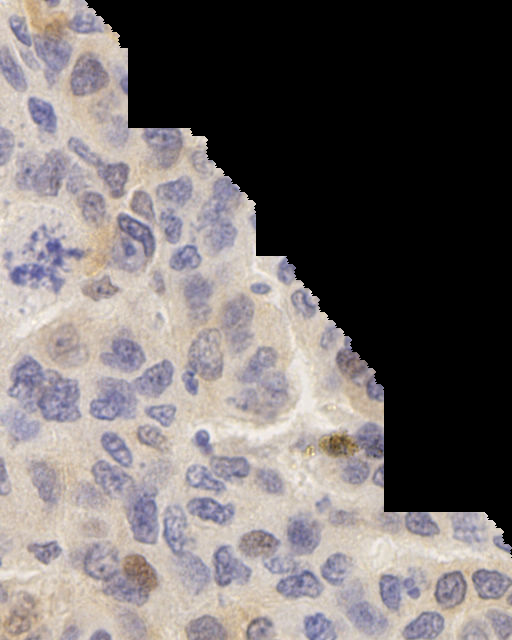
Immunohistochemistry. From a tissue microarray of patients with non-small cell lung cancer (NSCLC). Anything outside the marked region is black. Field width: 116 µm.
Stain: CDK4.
The field consists mainly of tumor tissue.